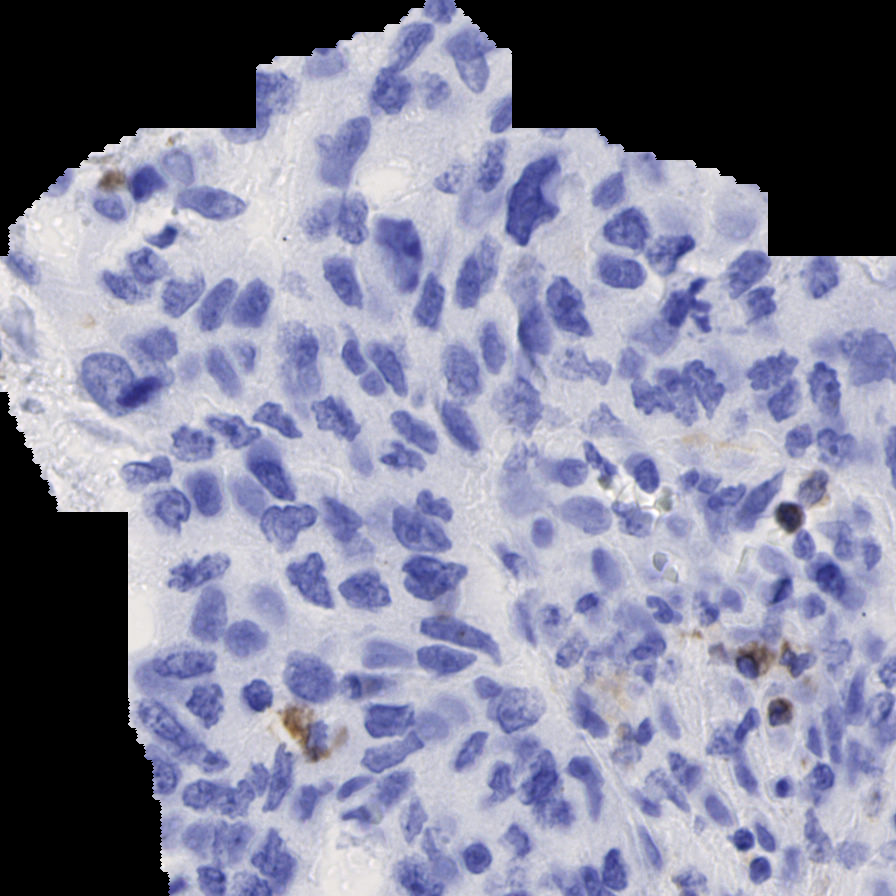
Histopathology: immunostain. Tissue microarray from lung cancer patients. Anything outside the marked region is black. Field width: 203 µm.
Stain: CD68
Tissue: tumor